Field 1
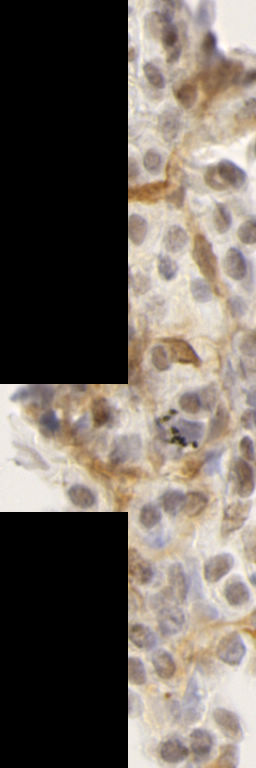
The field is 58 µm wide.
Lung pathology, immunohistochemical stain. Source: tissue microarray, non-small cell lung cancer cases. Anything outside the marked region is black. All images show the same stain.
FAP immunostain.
Alveoli.
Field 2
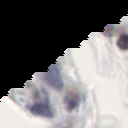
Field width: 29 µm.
The field consists mainly of alveoli.
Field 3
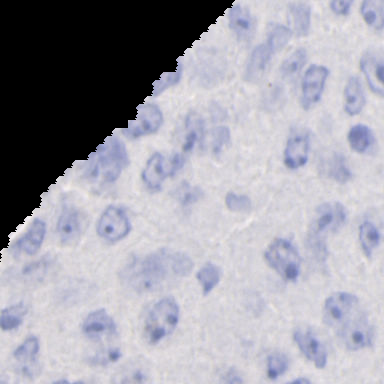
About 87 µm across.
Tissue type: tumor.